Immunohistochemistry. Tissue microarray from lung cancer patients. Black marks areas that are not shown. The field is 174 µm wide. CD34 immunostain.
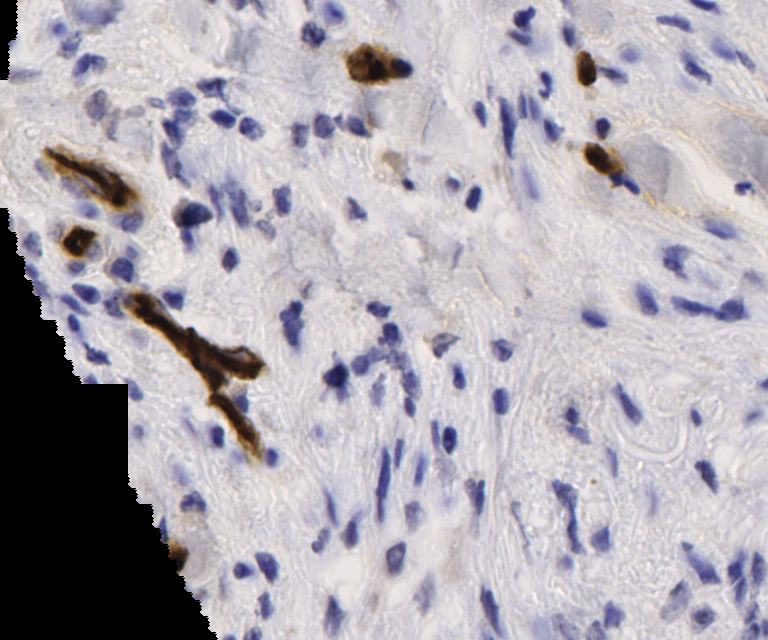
The field consists mainly of stroma.